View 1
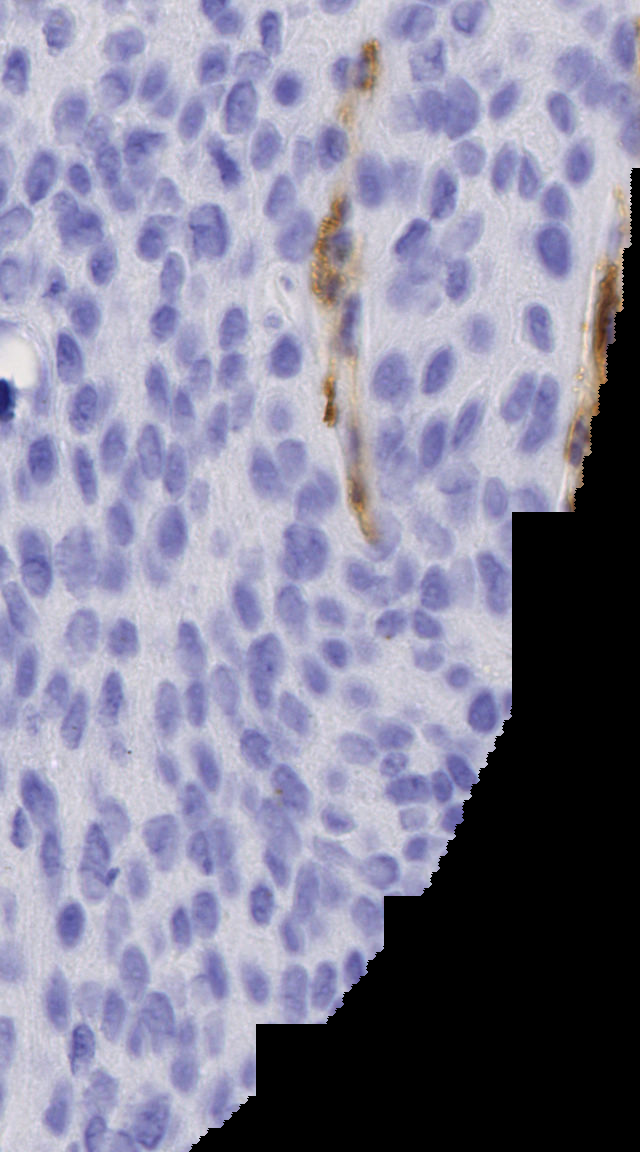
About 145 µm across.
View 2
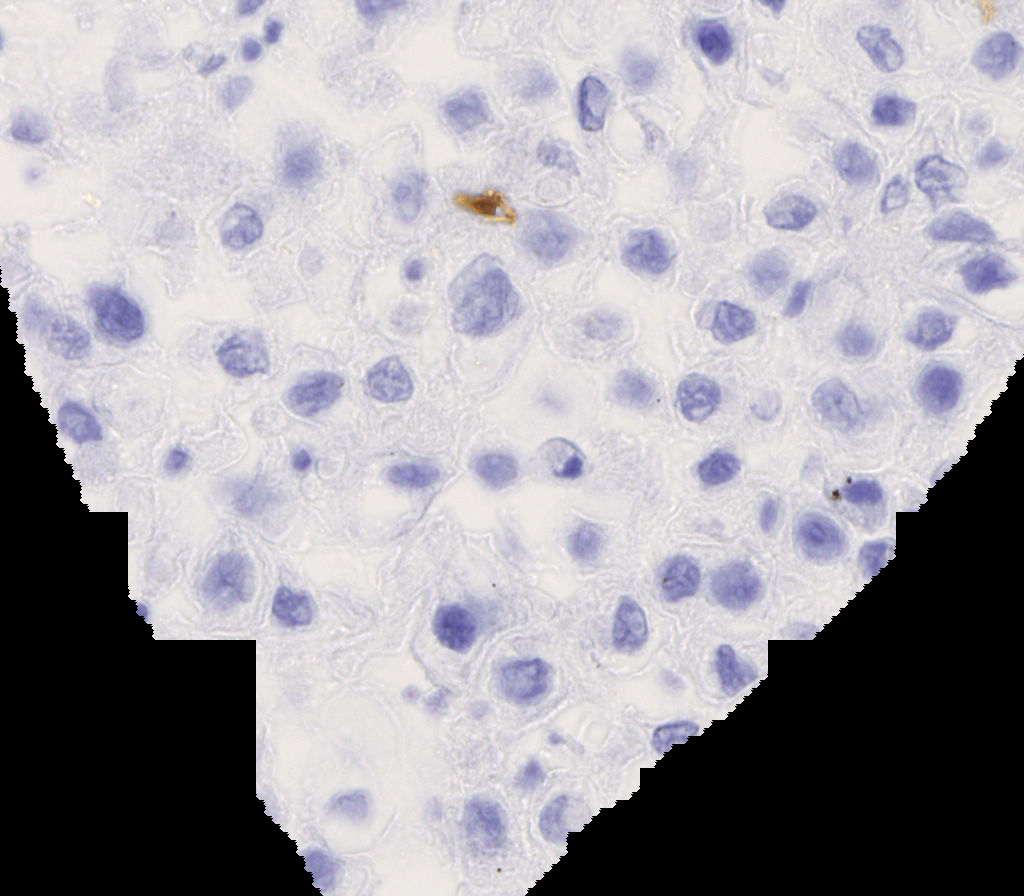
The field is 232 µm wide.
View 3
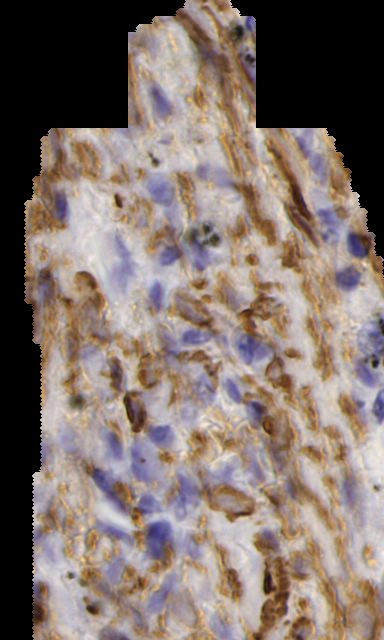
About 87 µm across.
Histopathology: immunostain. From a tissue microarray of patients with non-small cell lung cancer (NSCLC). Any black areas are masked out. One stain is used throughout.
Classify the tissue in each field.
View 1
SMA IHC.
Tumor cells.
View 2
Tumor cells.
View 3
Stroma.